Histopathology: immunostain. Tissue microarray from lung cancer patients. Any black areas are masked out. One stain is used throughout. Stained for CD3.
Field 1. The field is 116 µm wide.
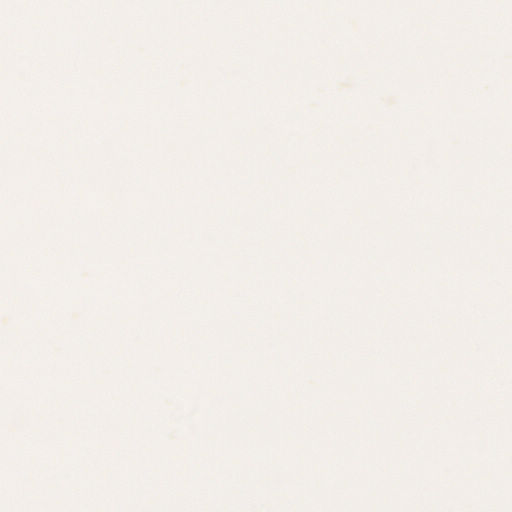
Tissue type: background.
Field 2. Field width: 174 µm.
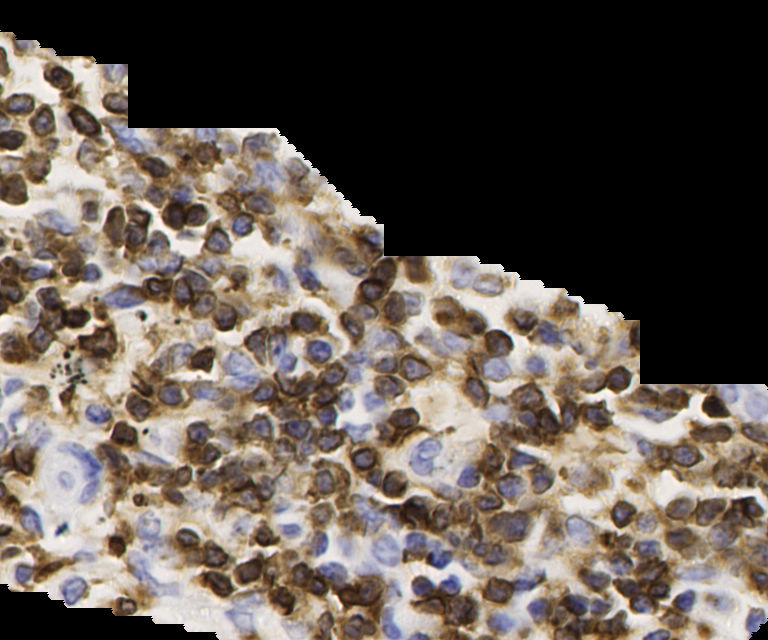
Immune cells.